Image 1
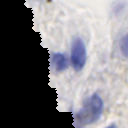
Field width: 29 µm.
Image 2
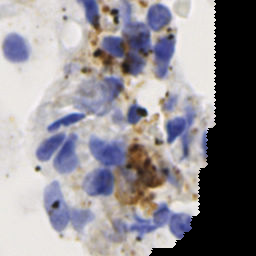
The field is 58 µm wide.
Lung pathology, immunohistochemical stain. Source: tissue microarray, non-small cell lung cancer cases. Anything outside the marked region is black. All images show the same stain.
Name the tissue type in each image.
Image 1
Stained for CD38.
Alveolar tissue.
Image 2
Alveolar tissue.